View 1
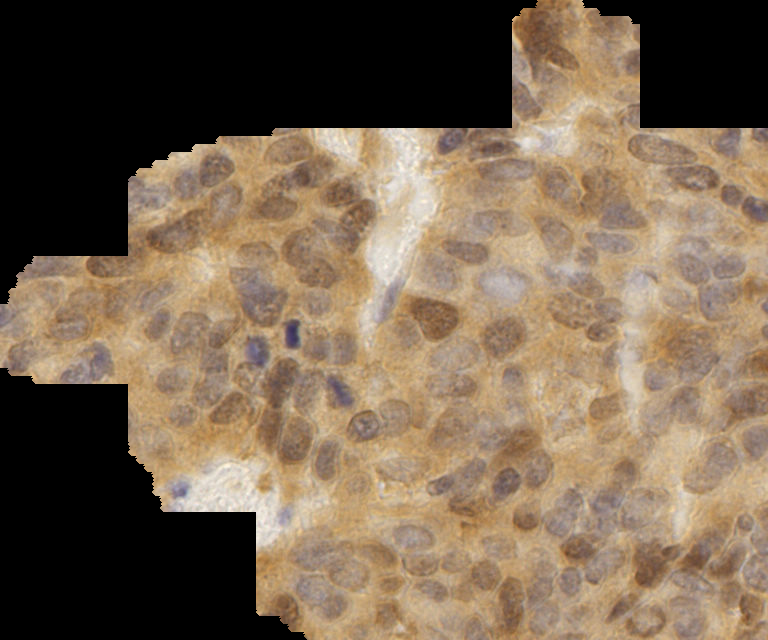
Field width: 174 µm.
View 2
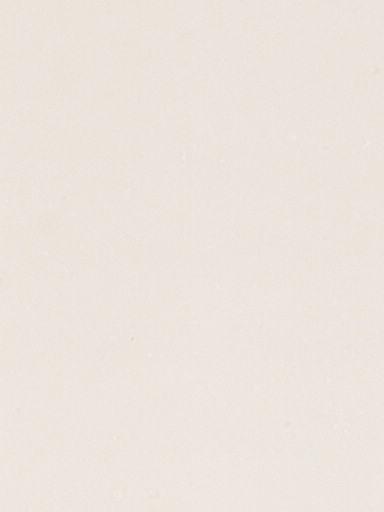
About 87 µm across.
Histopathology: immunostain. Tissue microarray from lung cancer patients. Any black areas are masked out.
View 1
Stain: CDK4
Tissue: tumor
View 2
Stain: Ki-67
Tissue: background